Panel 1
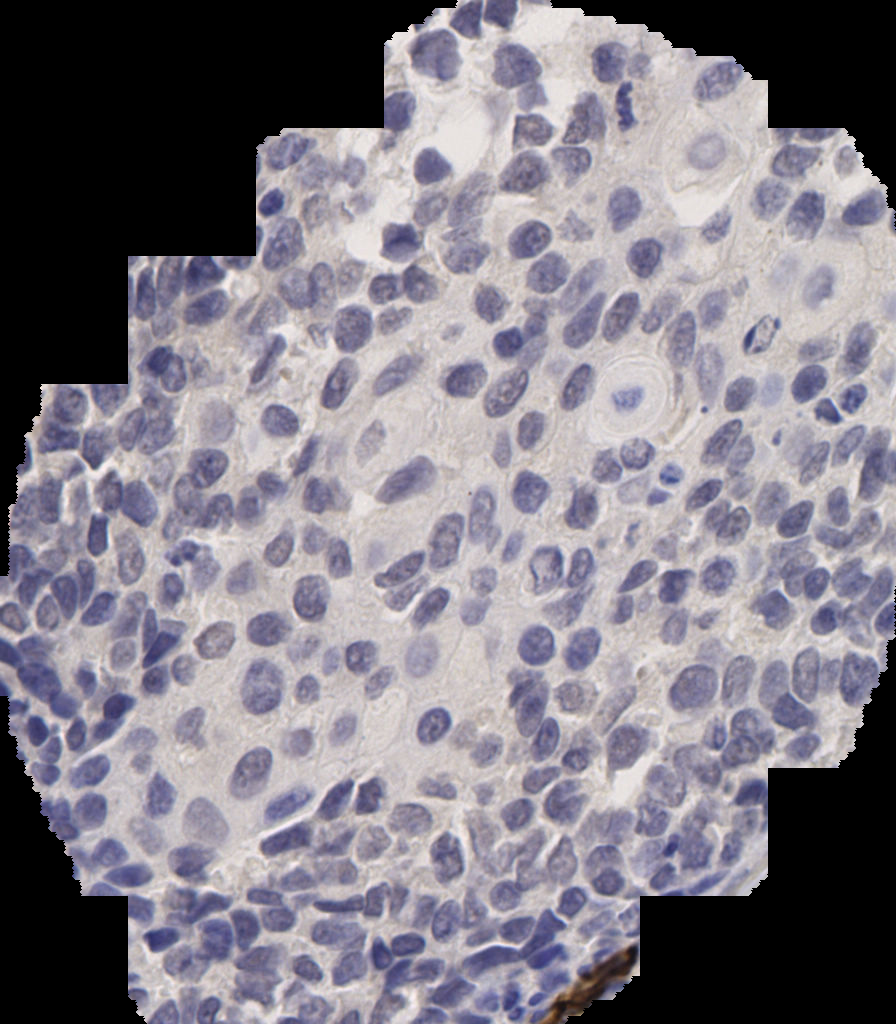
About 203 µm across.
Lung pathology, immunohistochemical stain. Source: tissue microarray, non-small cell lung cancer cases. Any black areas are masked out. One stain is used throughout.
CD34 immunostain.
The field consists mainly of tumor cells.
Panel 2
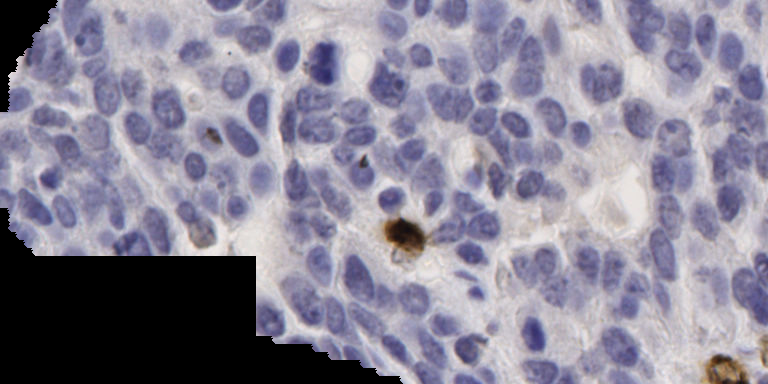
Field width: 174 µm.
Tissue type: tumor cells.
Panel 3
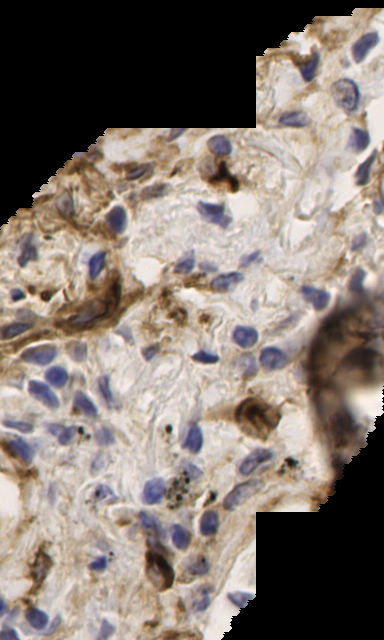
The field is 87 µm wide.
The field consists mainly of stroma.
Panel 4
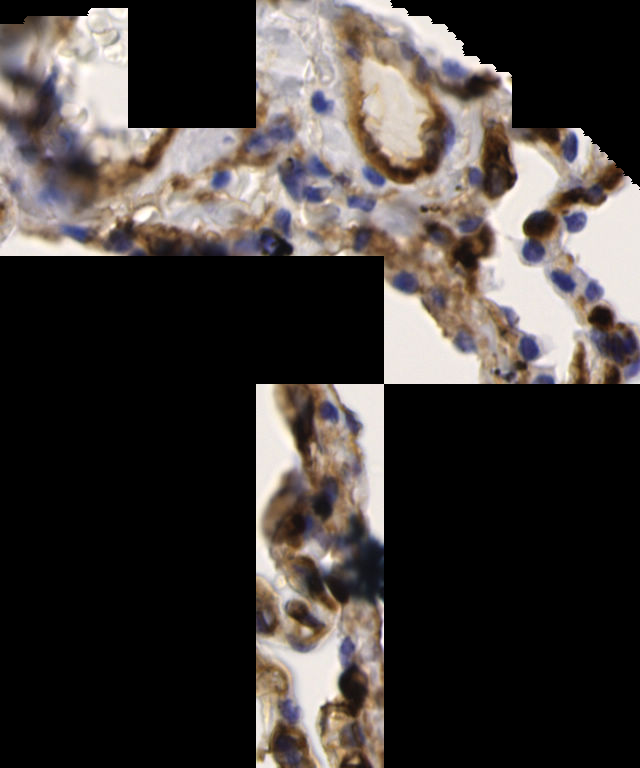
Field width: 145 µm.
Tissue type: alveolar tissue.